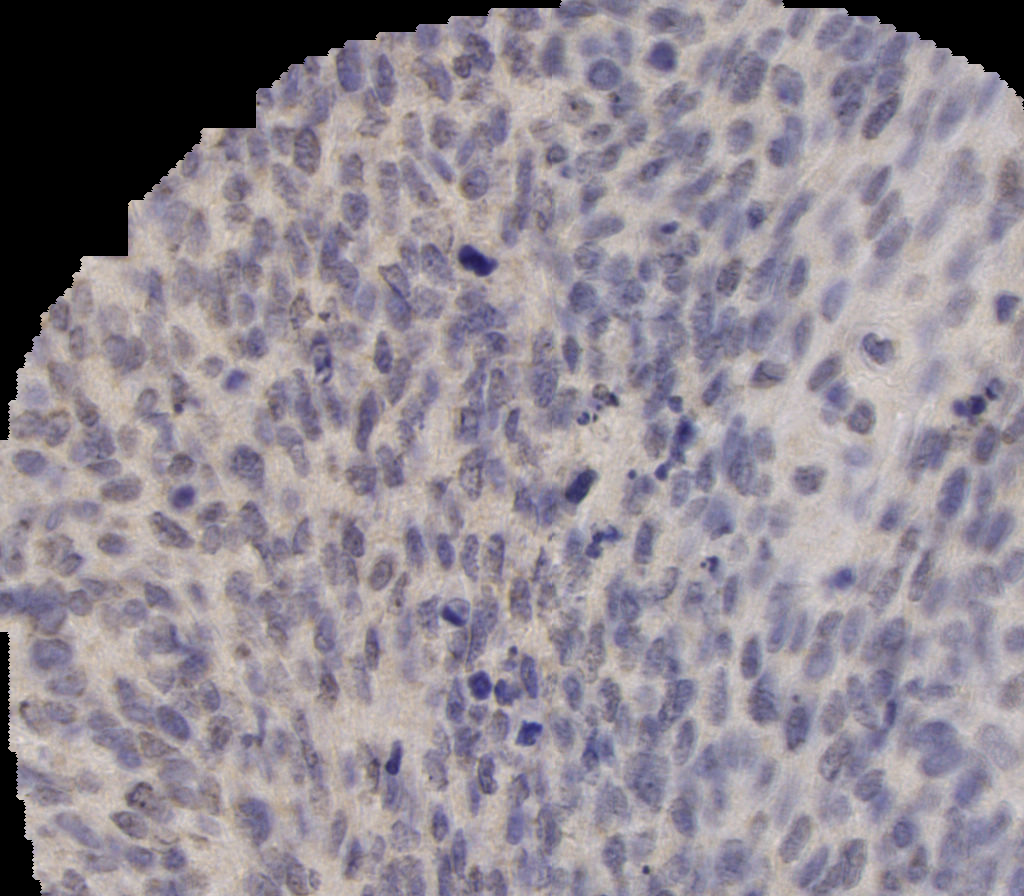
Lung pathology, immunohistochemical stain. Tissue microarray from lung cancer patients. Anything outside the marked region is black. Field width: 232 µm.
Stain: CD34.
The field consists mainly of tumor tissue.